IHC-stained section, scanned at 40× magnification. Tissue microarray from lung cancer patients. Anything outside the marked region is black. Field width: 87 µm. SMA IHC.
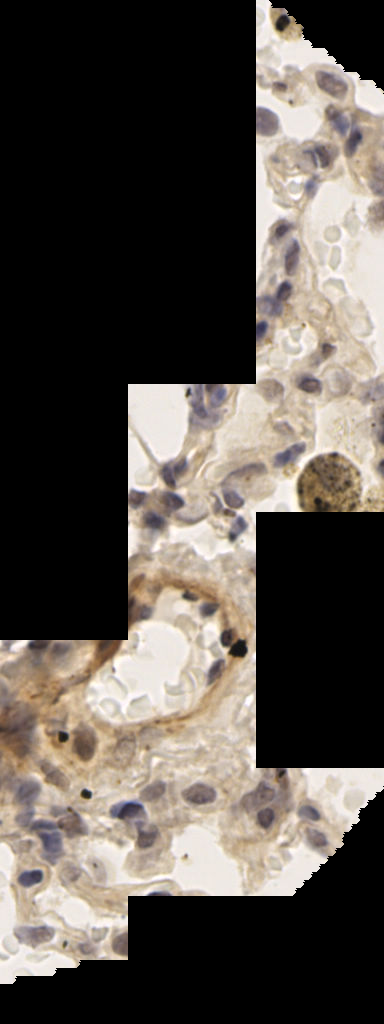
The region was marked as alveoli.